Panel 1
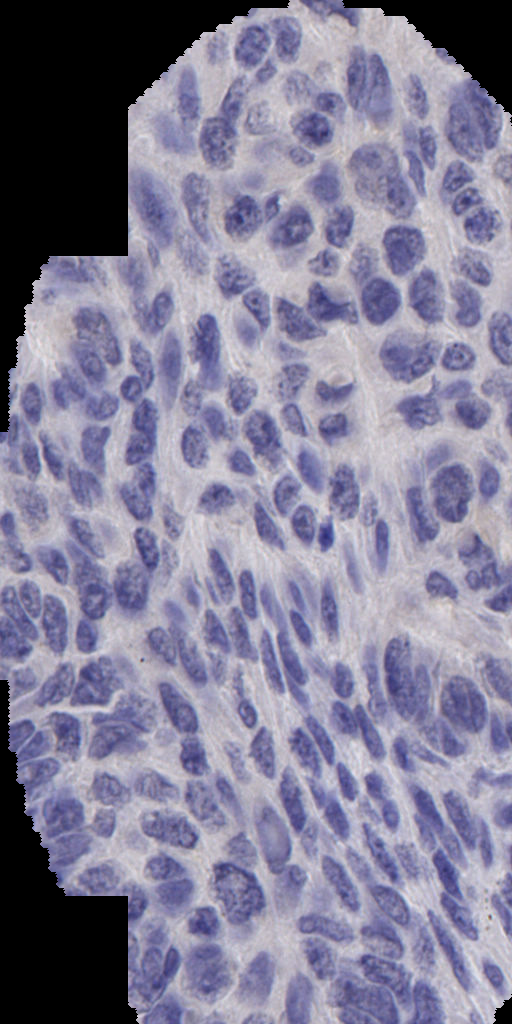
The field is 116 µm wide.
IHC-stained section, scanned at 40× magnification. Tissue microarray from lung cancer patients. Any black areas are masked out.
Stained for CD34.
The region was marked as tumor.
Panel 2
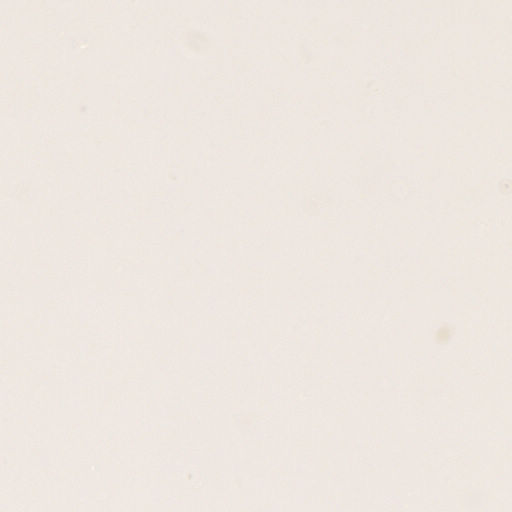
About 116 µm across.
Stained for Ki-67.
Tissue type: background.